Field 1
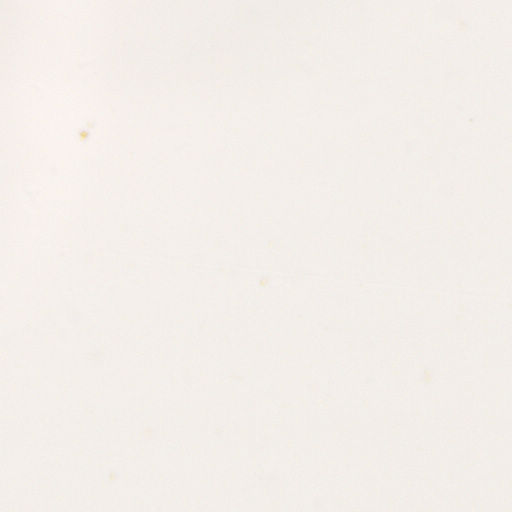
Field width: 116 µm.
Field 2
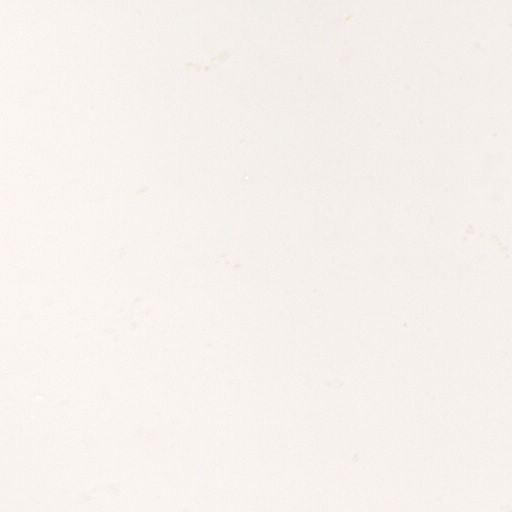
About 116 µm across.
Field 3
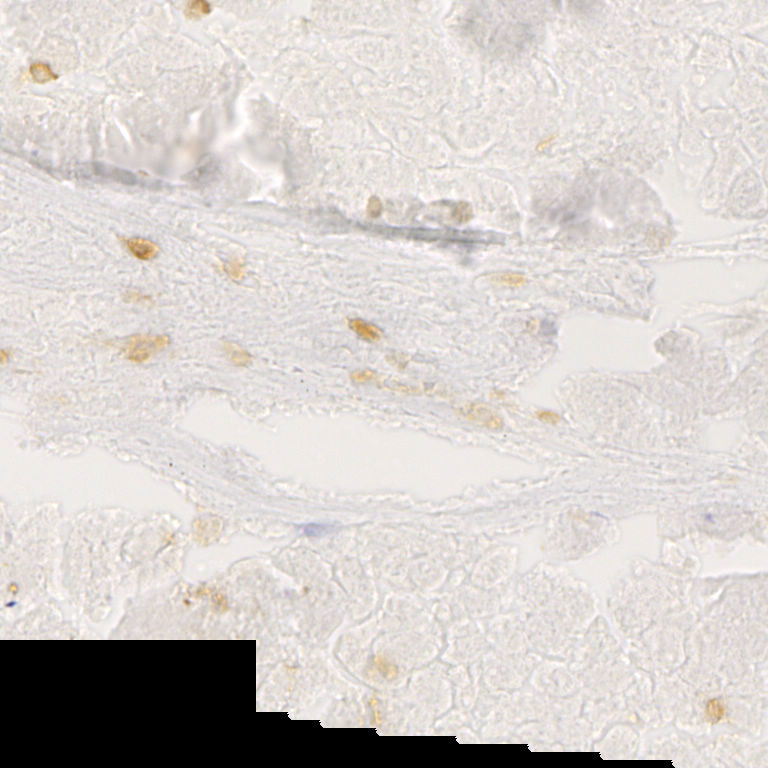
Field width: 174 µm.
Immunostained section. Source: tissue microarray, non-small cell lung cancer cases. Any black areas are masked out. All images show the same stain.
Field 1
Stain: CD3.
Background.
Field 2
Tissue type: background.
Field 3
Predominantly necrotic tissue.